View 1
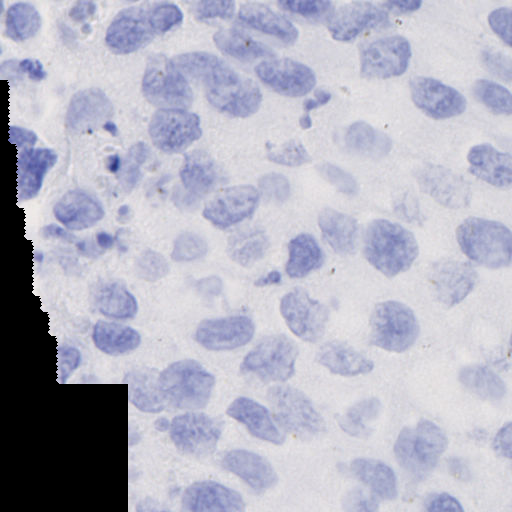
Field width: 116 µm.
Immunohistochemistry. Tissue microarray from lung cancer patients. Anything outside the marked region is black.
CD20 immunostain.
Predominantly tumor.
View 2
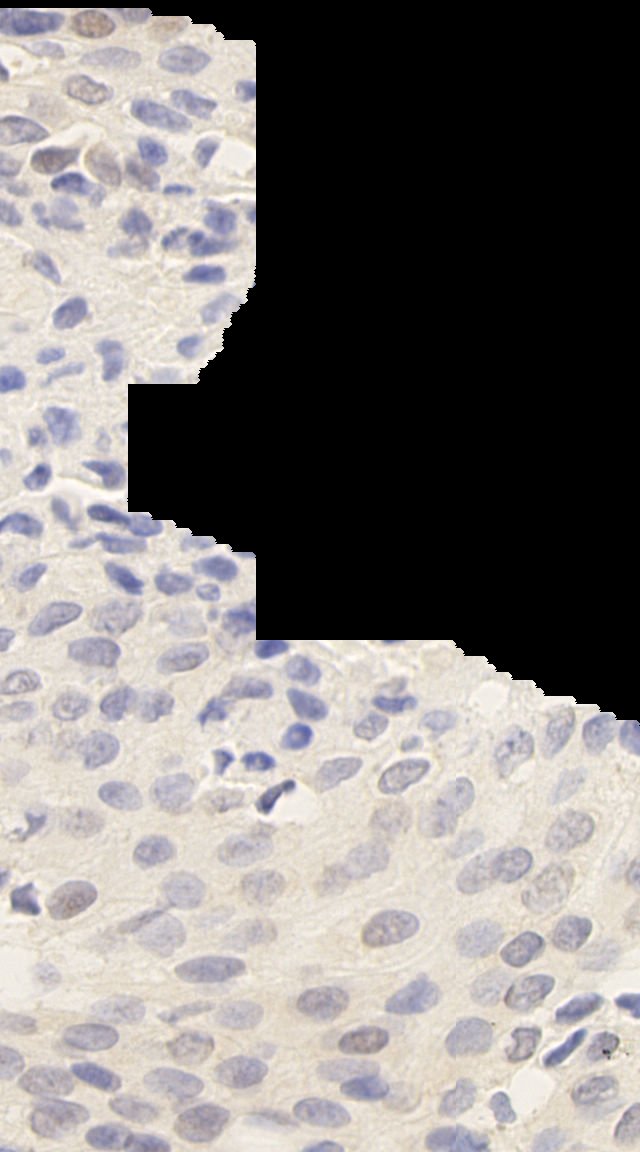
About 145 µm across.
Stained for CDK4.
Tumor.